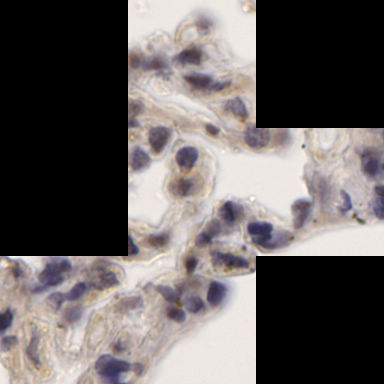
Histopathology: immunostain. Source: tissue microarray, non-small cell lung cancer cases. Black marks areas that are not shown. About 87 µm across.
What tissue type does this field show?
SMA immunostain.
Alveolar tissue.